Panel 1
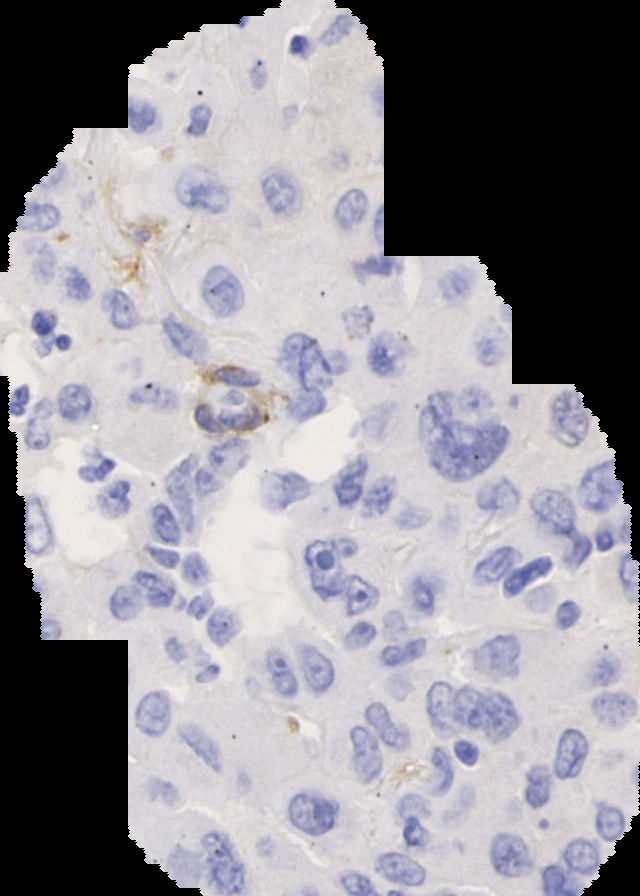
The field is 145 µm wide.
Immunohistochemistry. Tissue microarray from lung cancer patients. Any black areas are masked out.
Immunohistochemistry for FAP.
Tumor tissue.
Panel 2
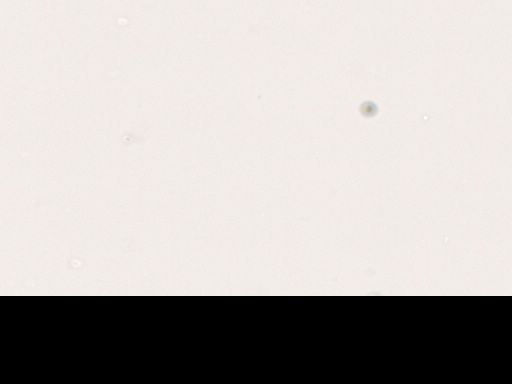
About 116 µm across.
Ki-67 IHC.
Tissue type: background.
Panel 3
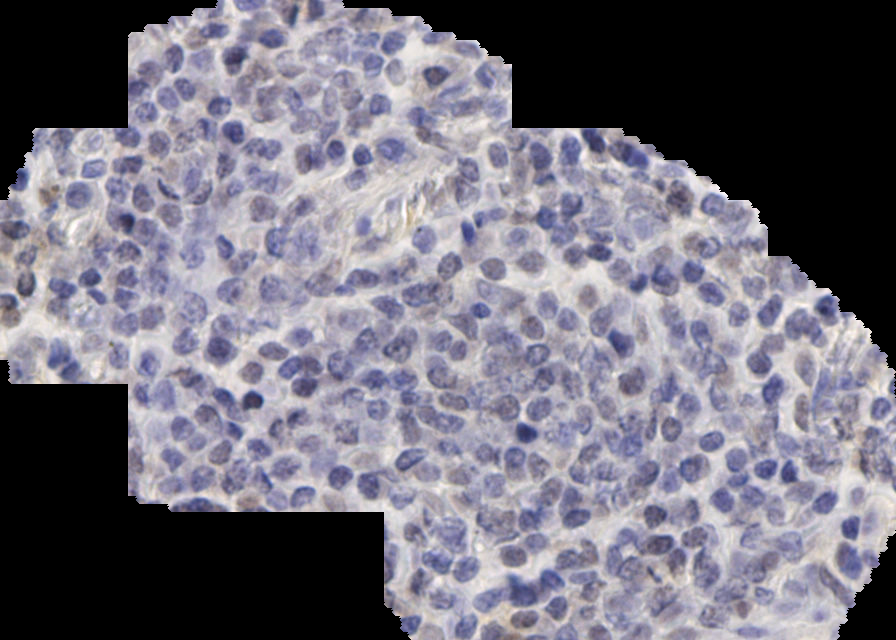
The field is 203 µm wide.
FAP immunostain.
Predominantly immune cells.
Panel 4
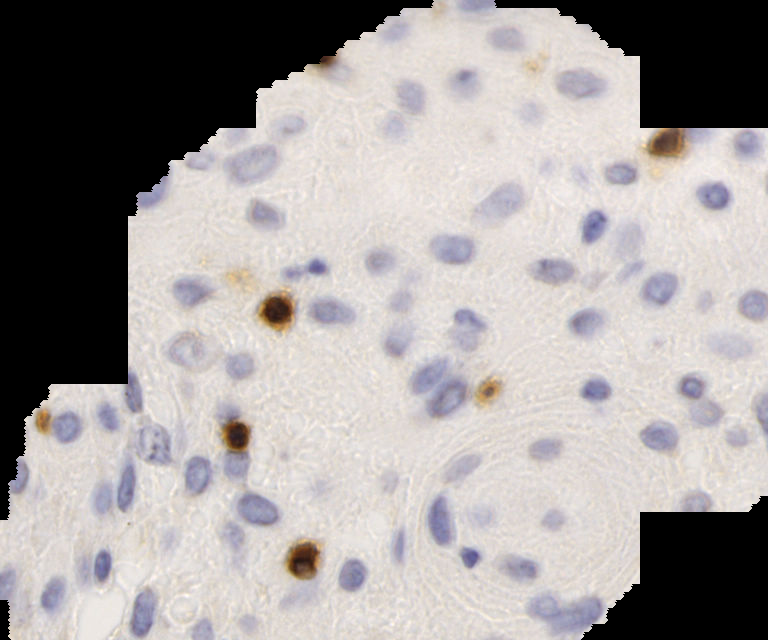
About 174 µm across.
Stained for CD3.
This field shows tumor tissue.
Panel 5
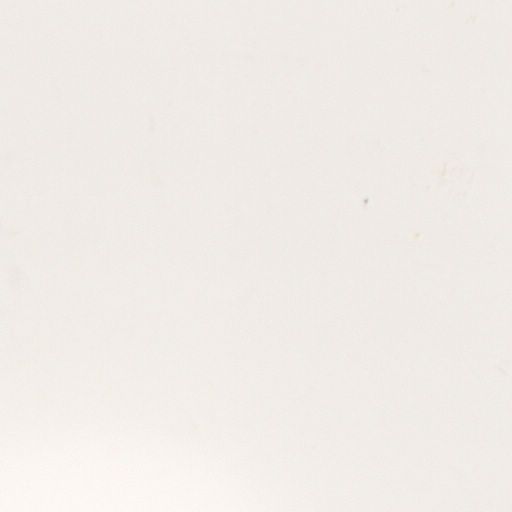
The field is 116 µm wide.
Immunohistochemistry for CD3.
Labeled "background".
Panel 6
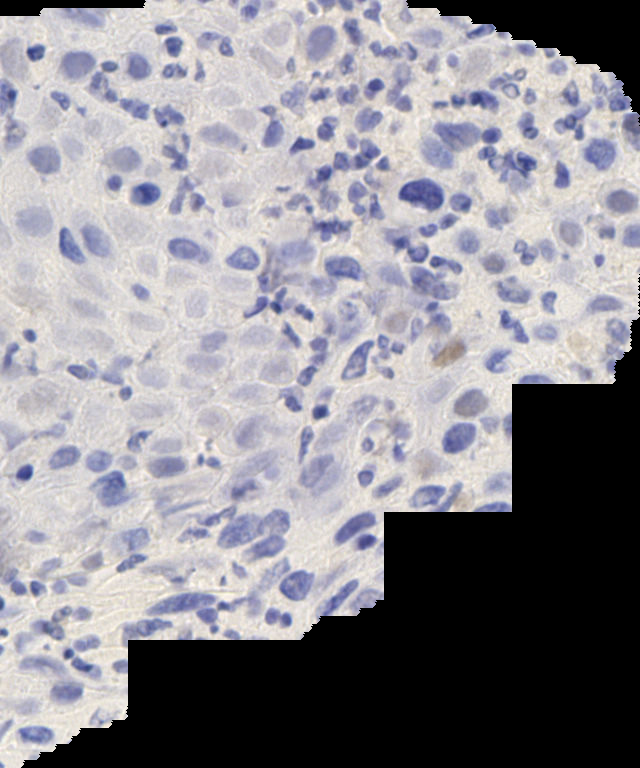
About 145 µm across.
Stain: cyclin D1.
Stromal tissue.